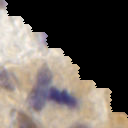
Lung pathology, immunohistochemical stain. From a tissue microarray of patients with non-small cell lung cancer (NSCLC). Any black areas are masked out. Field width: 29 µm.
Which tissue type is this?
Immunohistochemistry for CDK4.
Tumor.